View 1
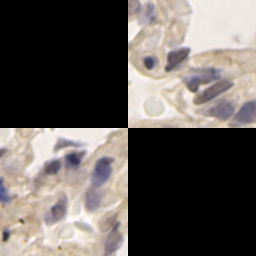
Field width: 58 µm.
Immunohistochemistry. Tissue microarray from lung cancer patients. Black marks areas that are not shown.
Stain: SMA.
This field shows alveoli.
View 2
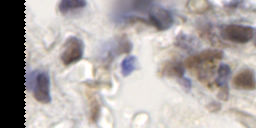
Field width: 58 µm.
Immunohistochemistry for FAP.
Alveoli.
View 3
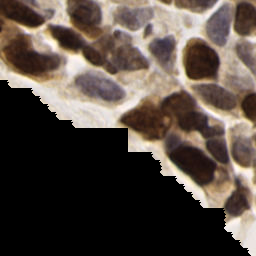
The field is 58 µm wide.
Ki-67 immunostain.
Predominantly tumor.